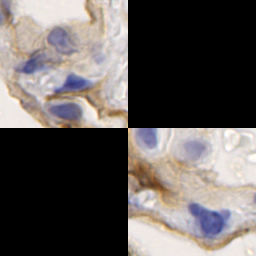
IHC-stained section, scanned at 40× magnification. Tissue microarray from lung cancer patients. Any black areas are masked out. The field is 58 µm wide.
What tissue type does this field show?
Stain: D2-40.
Alveolar tissue.